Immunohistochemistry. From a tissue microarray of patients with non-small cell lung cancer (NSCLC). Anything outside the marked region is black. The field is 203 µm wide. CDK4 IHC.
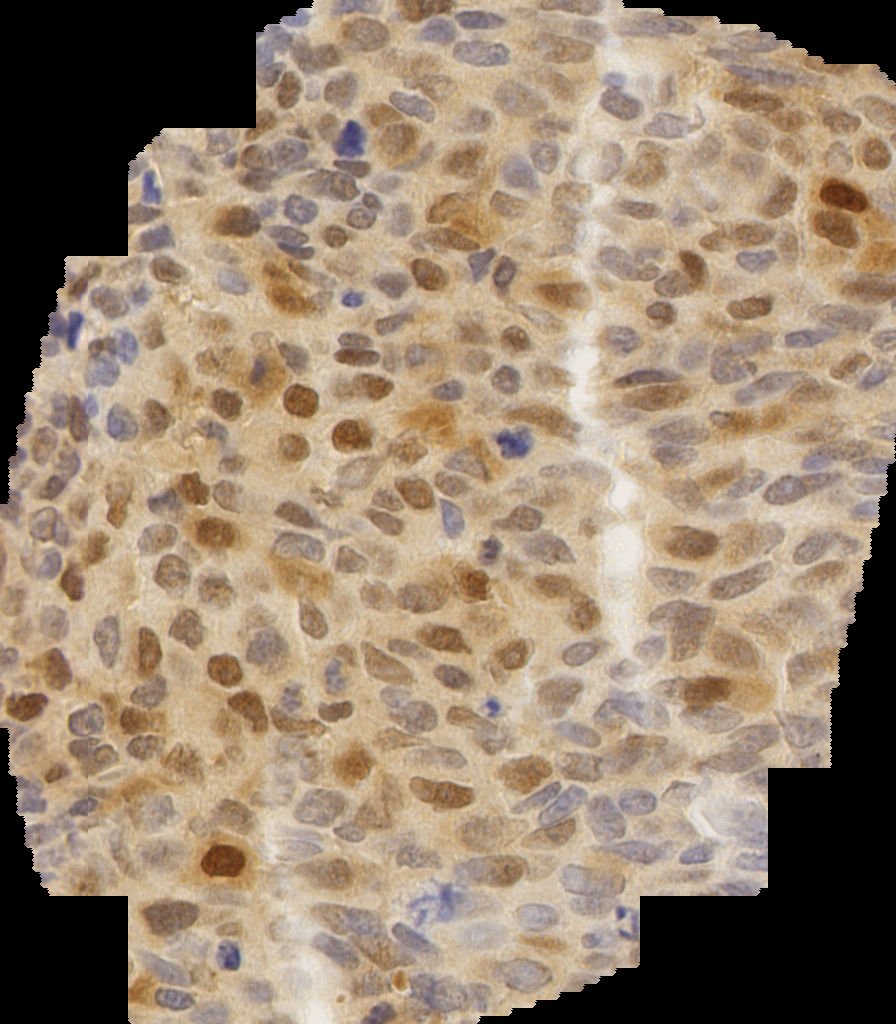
Tissue: tumor